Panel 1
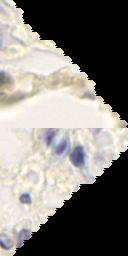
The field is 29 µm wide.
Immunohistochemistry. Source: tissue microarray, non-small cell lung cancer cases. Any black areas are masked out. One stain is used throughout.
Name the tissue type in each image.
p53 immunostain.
Alveolar tissue.
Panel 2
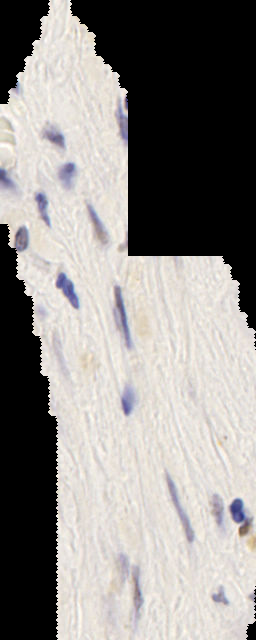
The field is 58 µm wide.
Stroma.
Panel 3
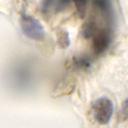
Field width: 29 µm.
Alveolar tissue.